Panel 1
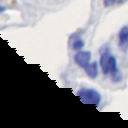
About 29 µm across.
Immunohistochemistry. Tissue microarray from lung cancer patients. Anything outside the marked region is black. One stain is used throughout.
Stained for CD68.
The region was marked as alveolar tissue.
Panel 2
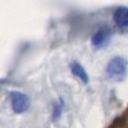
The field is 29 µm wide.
Predominantly alveolar tissue.